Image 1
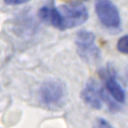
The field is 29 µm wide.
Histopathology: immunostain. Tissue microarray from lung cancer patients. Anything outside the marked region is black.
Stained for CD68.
This field shows alveoli.
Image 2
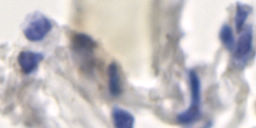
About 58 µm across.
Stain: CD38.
Alveoli.
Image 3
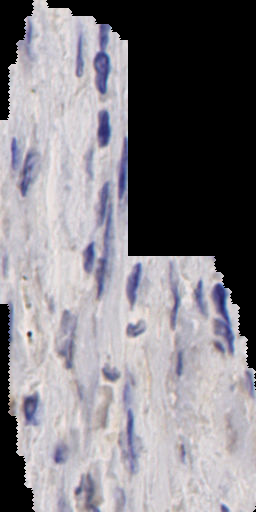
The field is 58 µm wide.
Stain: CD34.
Predominantly stroma.